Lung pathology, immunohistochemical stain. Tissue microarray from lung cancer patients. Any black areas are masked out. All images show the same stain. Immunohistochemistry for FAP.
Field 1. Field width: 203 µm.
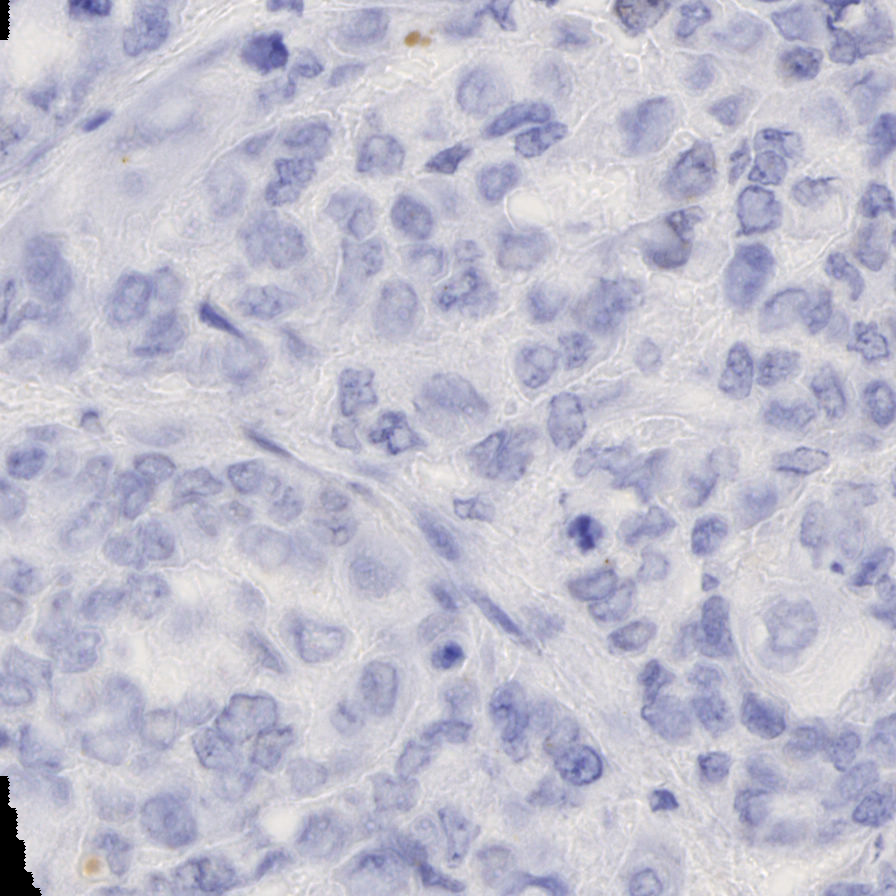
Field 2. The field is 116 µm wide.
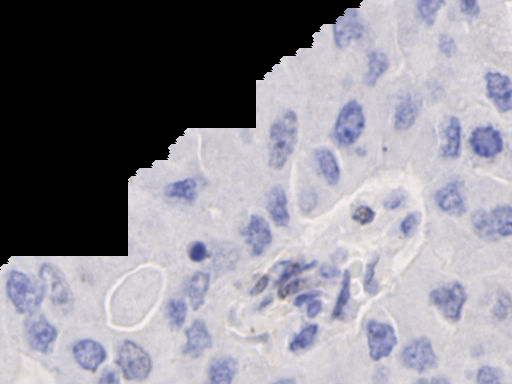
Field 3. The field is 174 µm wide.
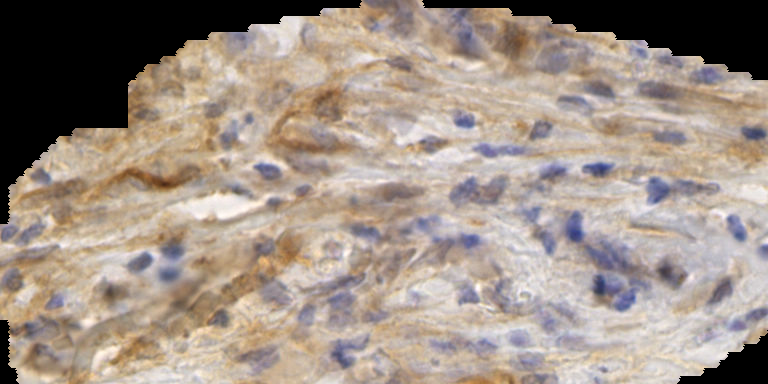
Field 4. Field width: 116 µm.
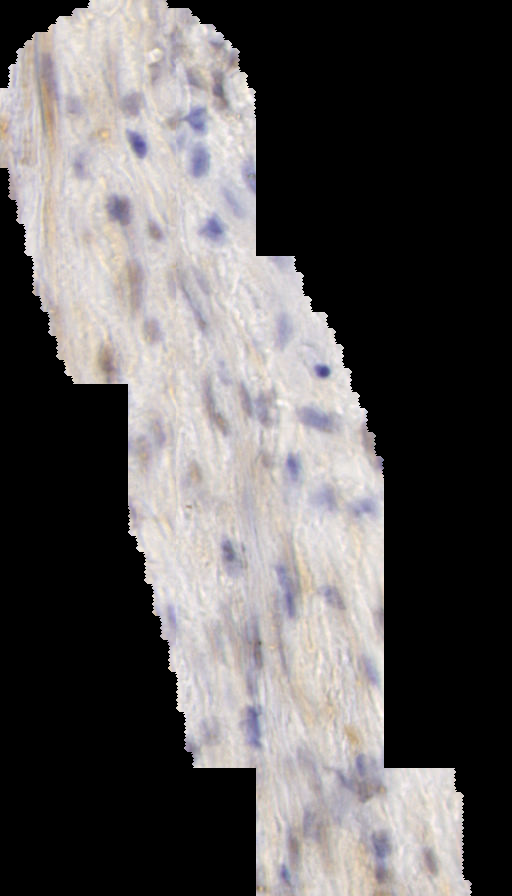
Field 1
This field shows tumor cells.
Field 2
The field consists mainly of tumor cells.
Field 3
Stromal tissue.
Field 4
This field shows stromal tissue.